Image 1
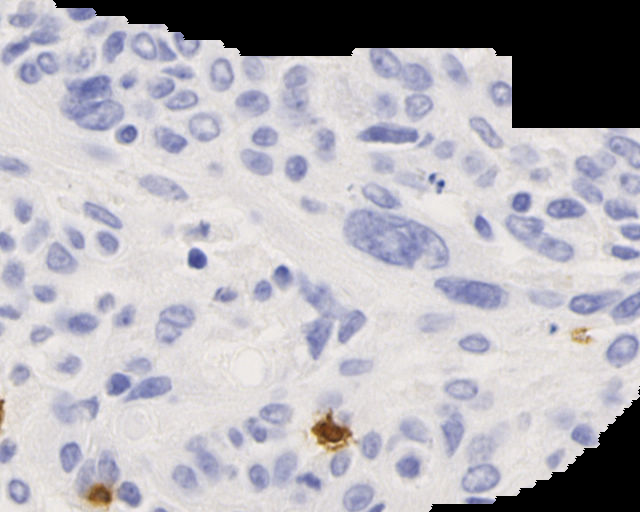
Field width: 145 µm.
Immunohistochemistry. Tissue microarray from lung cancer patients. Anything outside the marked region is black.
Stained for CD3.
Tumor.
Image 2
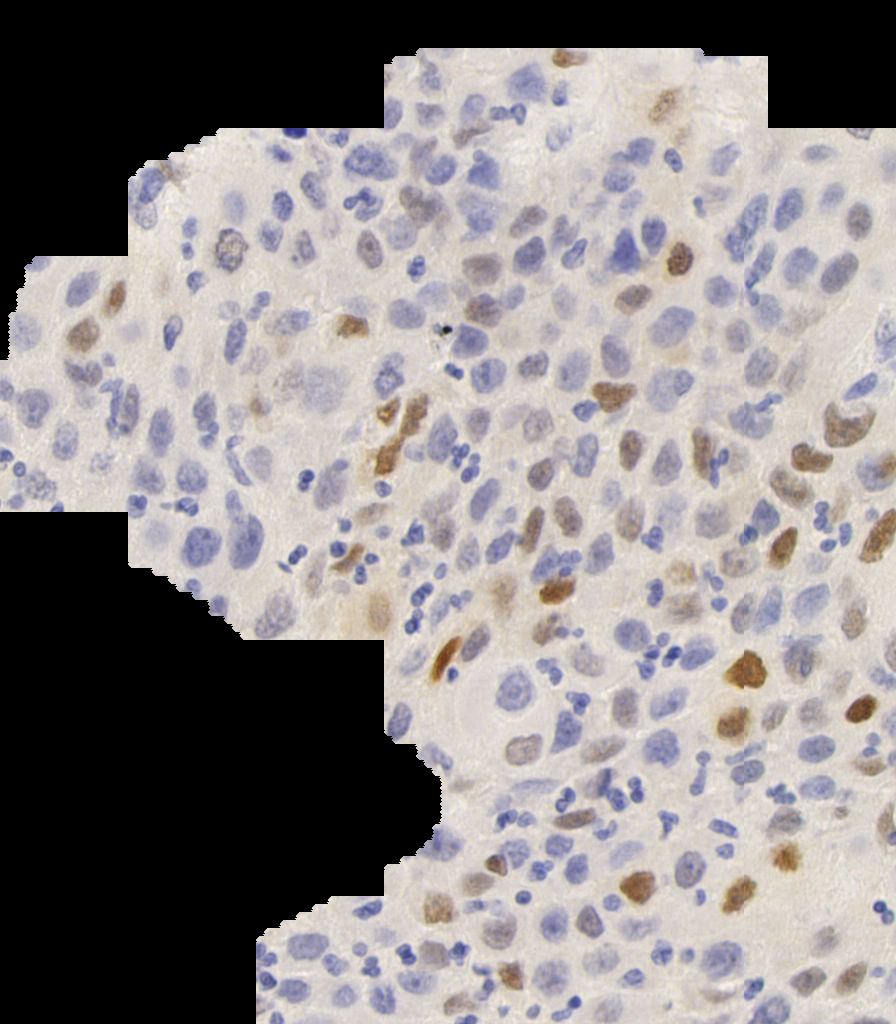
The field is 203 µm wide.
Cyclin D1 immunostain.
This field shows tumor.
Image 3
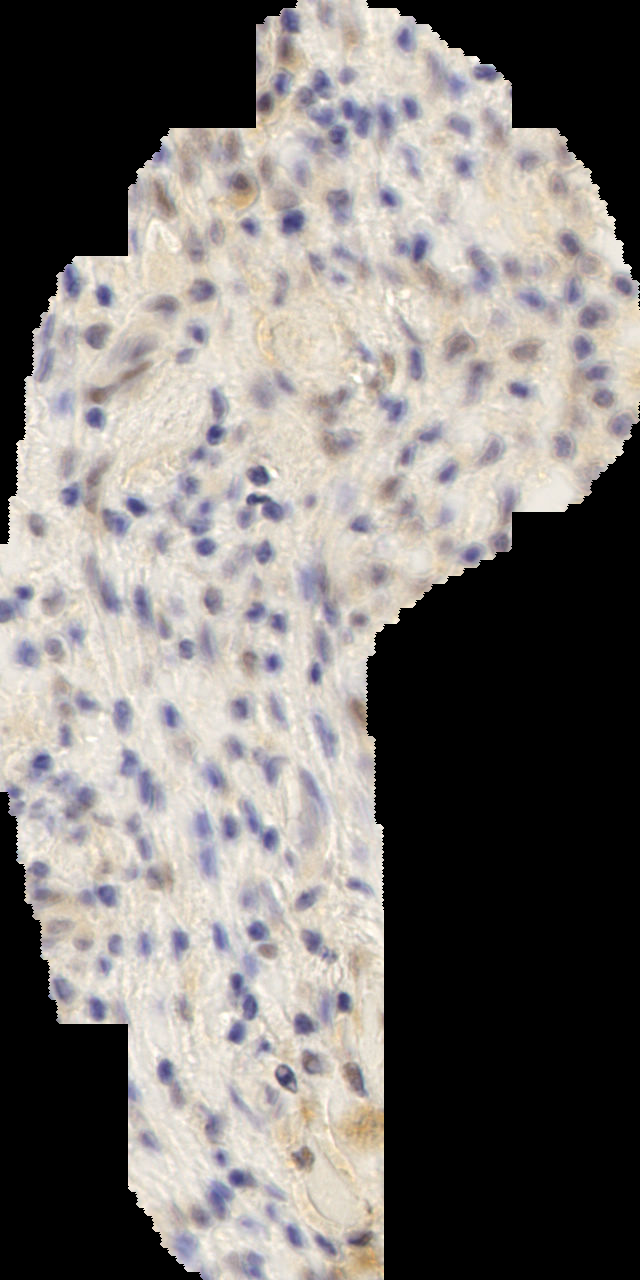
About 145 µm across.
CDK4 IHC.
The field consists mainly of stroma.